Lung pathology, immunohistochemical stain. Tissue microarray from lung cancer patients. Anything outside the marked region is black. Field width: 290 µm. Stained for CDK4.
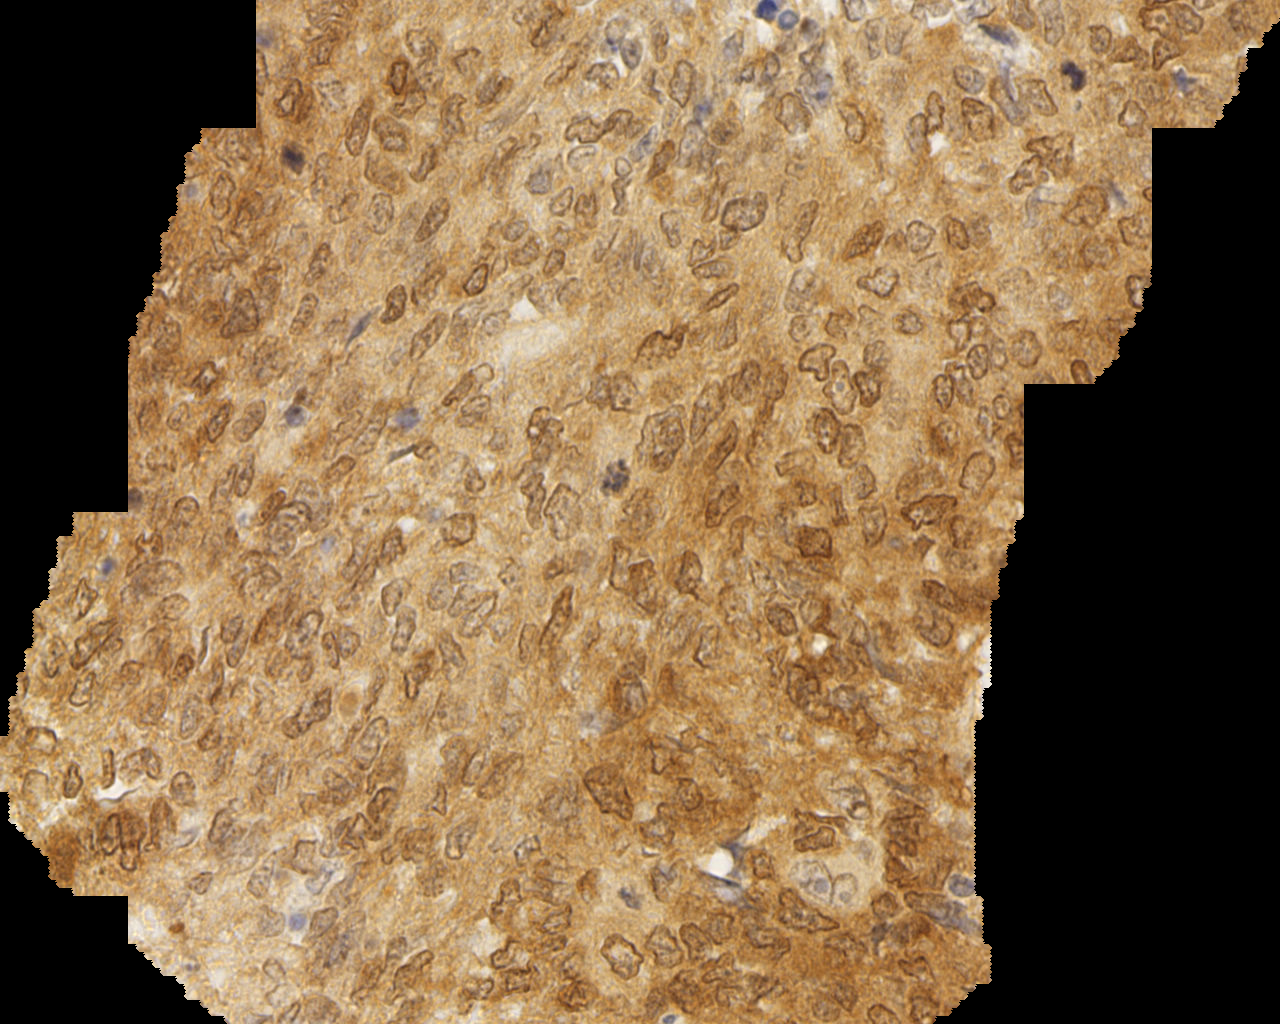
This field shows tumor.